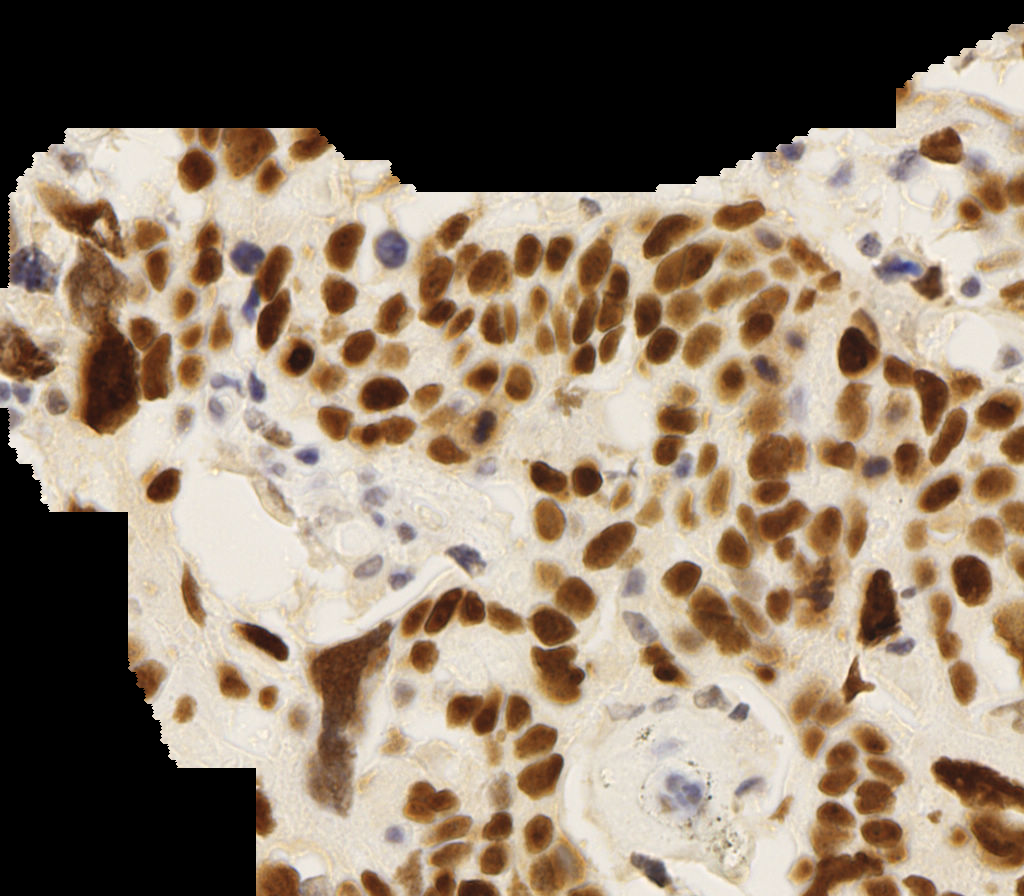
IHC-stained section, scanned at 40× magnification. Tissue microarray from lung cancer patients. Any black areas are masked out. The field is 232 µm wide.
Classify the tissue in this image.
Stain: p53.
Tumor tissue.